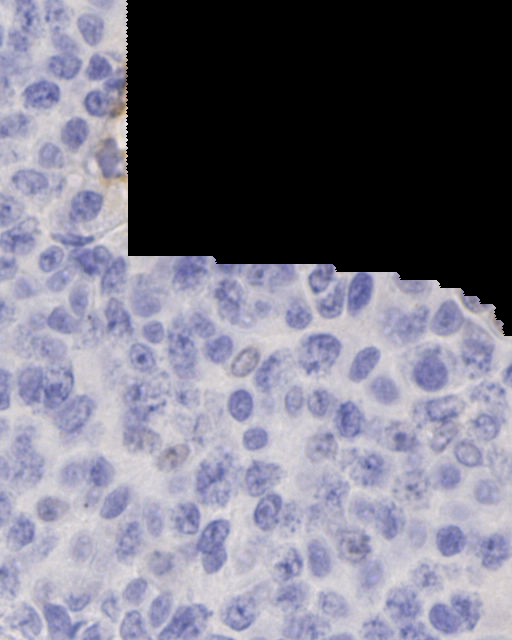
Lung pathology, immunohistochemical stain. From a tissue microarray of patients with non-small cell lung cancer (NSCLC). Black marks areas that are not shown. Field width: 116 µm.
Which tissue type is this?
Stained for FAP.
Tumor.